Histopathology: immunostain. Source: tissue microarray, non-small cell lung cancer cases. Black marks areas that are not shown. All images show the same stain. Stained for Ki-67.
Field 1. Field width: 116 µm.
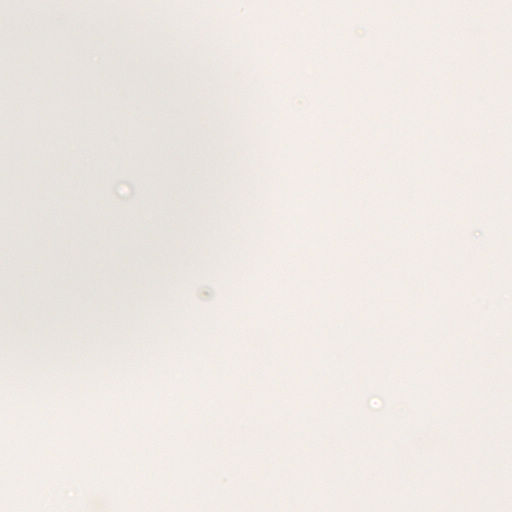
Labeled "background".
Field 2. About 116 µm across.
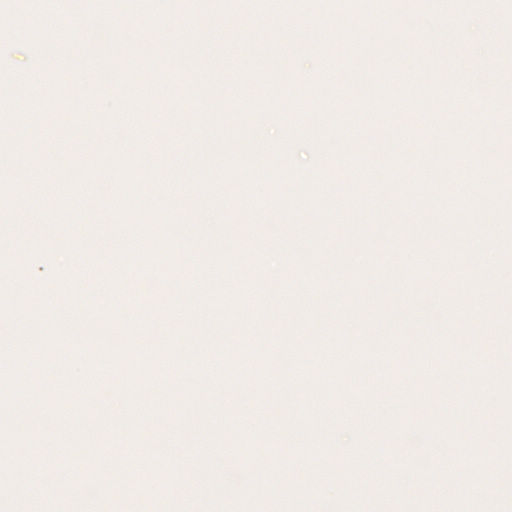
Tissue type: background.
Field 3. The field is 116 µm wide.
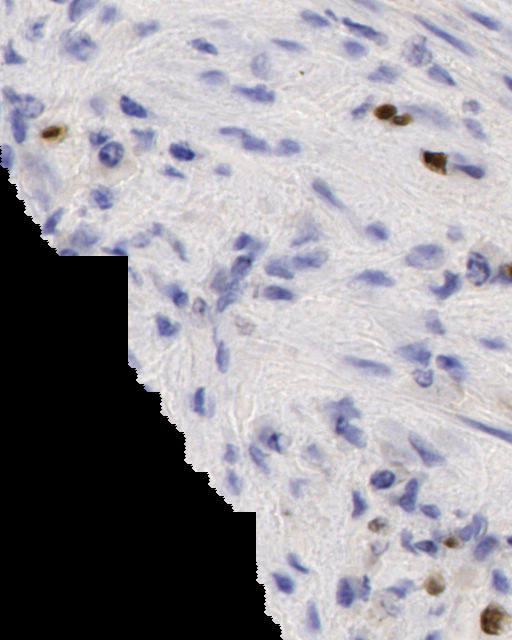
The field consists mainly of stroma.